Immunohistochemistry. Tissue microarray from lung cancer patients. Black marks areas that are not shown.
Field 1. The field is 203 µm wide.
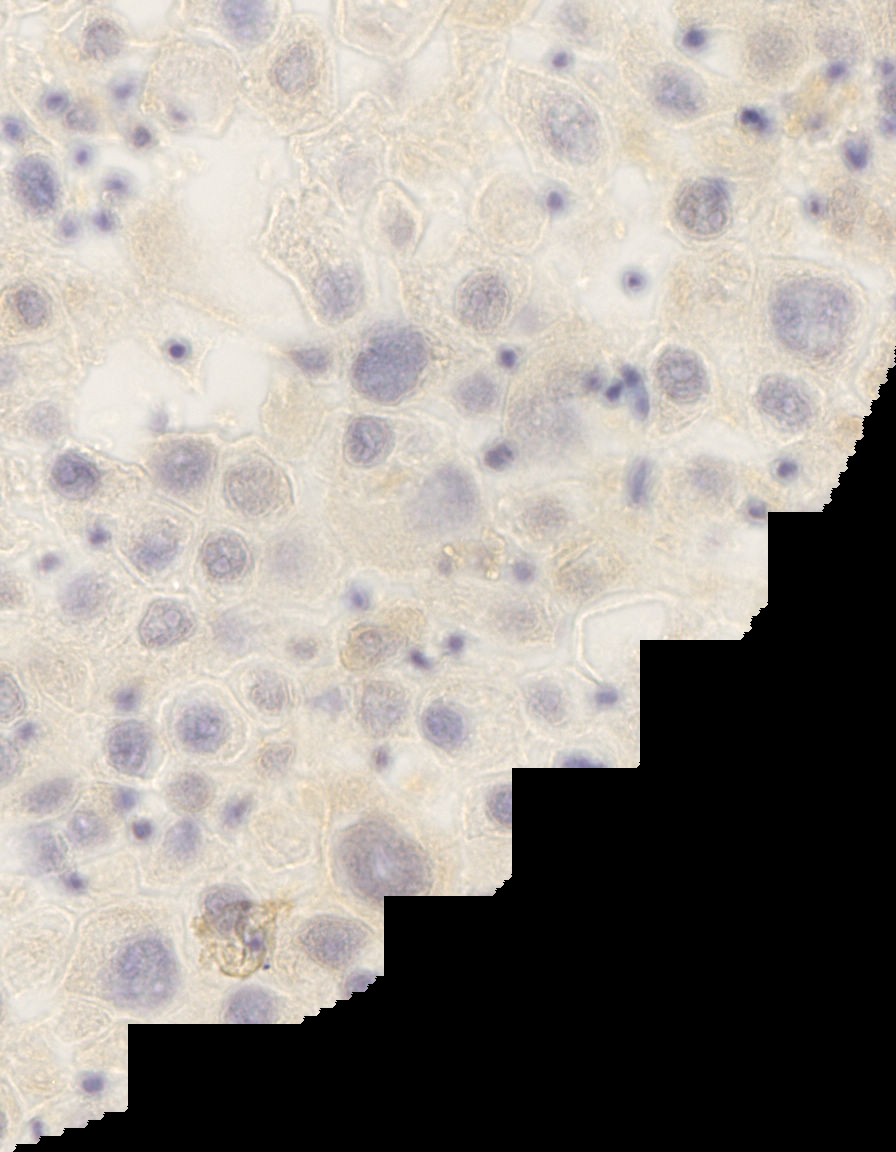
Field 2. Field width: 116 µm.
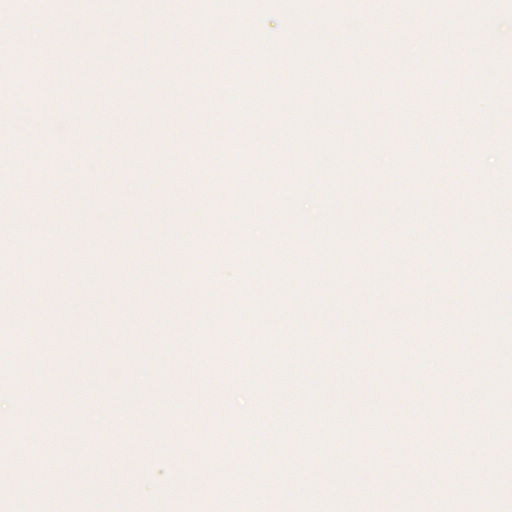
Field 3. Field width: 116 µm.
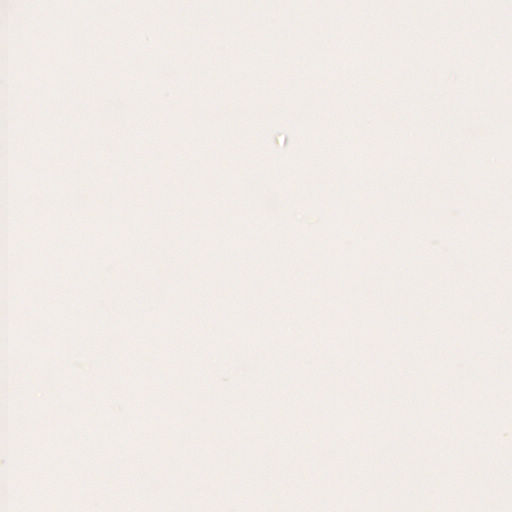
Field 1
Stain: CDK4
Tissue: tumor
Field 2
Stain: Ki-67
Tissue: background
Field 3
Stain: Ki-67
Tissue: background